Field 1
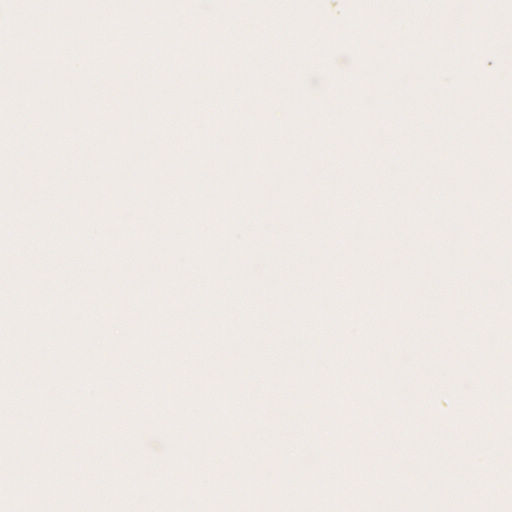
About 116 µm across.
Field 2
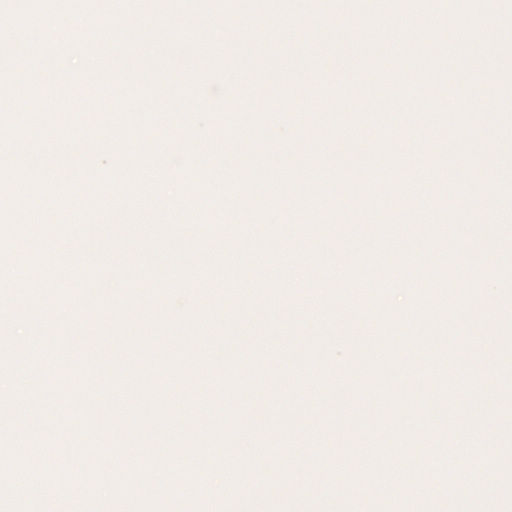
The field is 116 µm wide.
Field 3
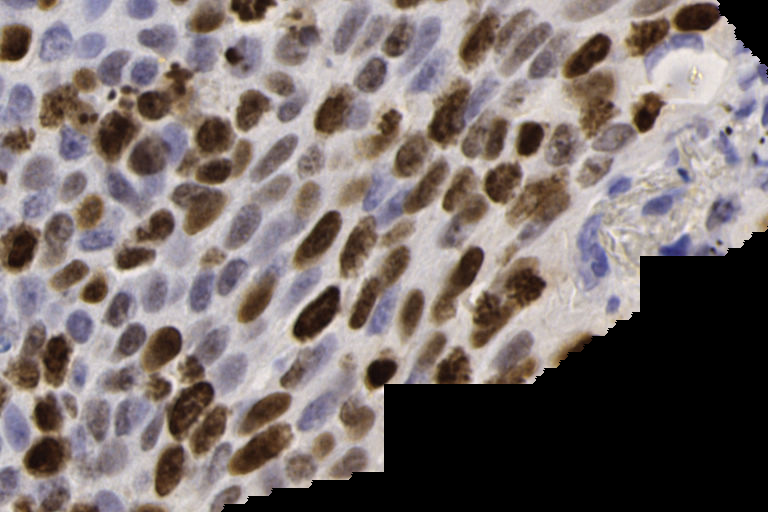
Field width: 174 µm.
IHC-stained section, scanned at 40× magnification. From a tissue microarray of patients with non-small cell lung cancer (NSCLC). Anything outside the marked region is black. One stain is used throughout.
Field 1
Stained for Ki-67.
Tissue type: background.
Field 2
Tissue type: background.
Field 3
Tumor cells.